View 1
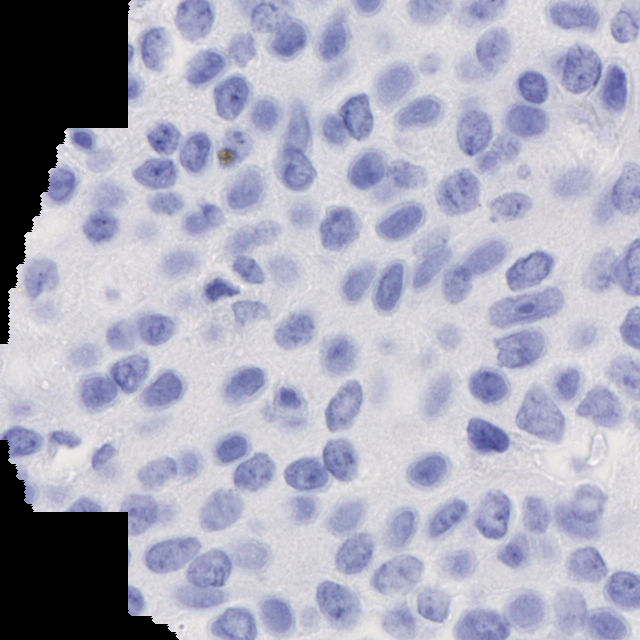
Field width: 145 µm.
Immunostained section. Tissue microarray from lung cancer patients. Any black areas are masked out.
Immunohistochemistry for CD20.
The field consists mainly of tumor.
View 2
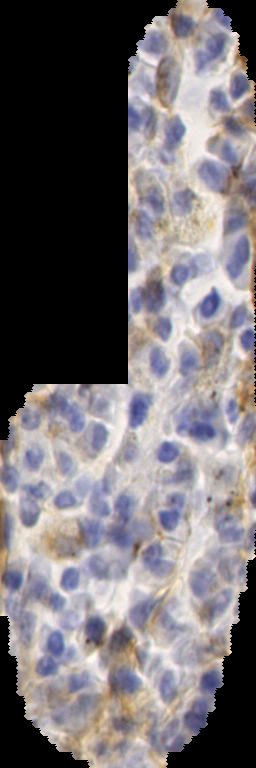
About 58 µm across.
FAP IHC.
Immune cells.
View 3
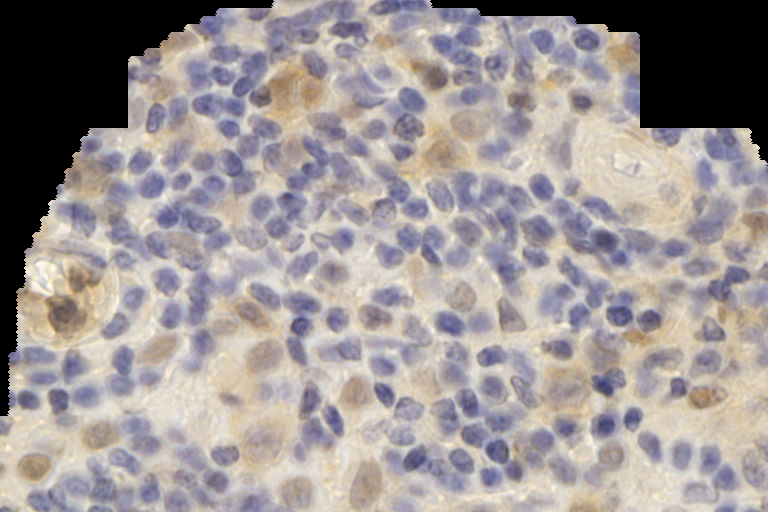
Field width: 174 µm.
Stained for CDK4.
The field consists mainly of immune cells.